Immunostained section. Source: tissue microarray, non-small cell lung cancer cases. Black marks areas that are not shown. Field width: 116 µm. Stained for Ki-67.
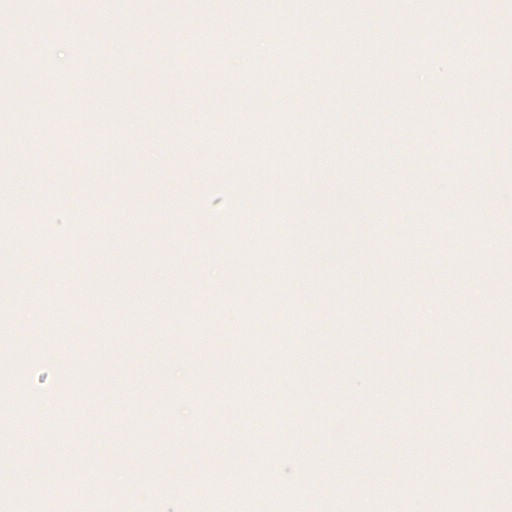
Tissue type: background.